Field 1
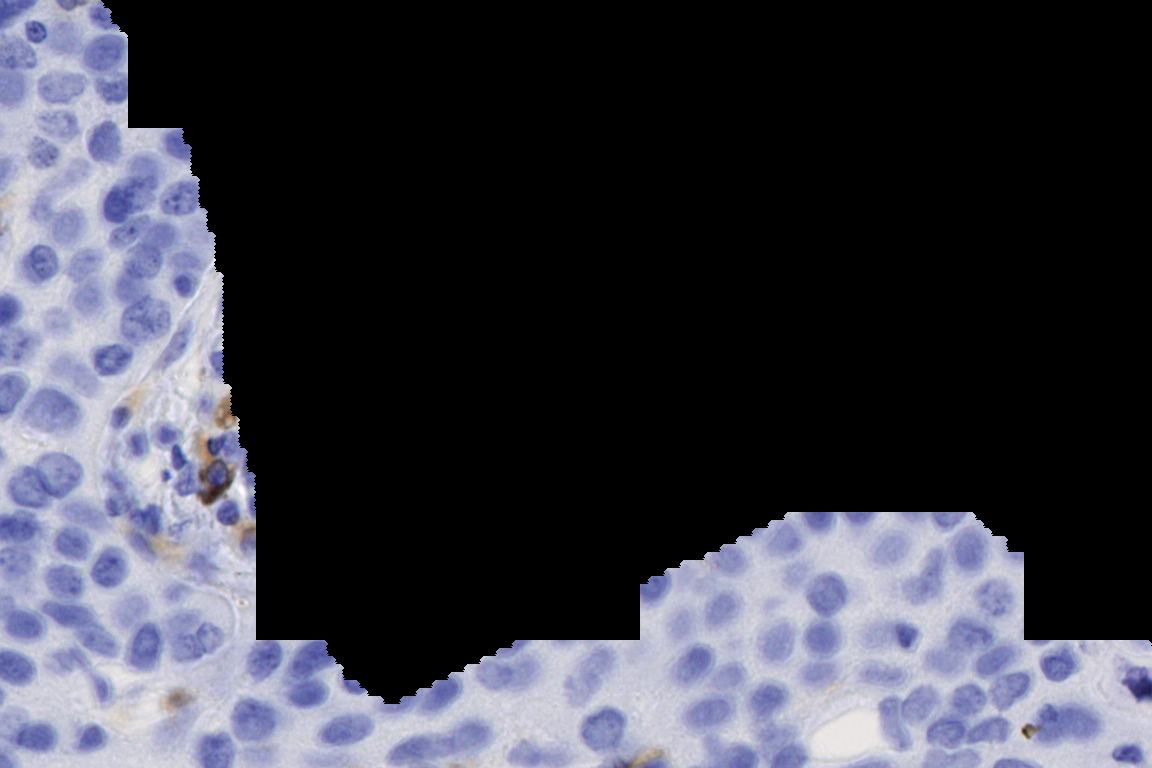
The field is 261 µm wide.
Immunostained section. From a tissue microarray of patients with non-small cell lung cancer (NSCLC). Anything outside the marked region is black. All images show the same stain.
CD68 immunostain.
This field shows tumor.
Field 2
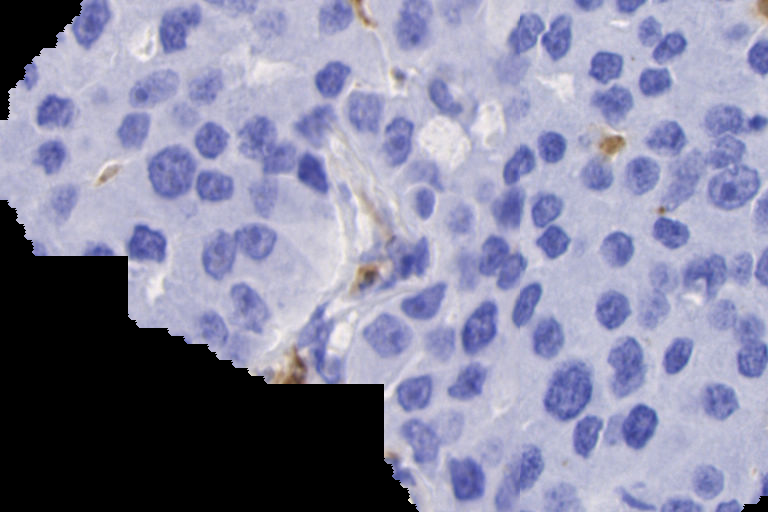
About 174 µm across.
Tissue type: tumor.
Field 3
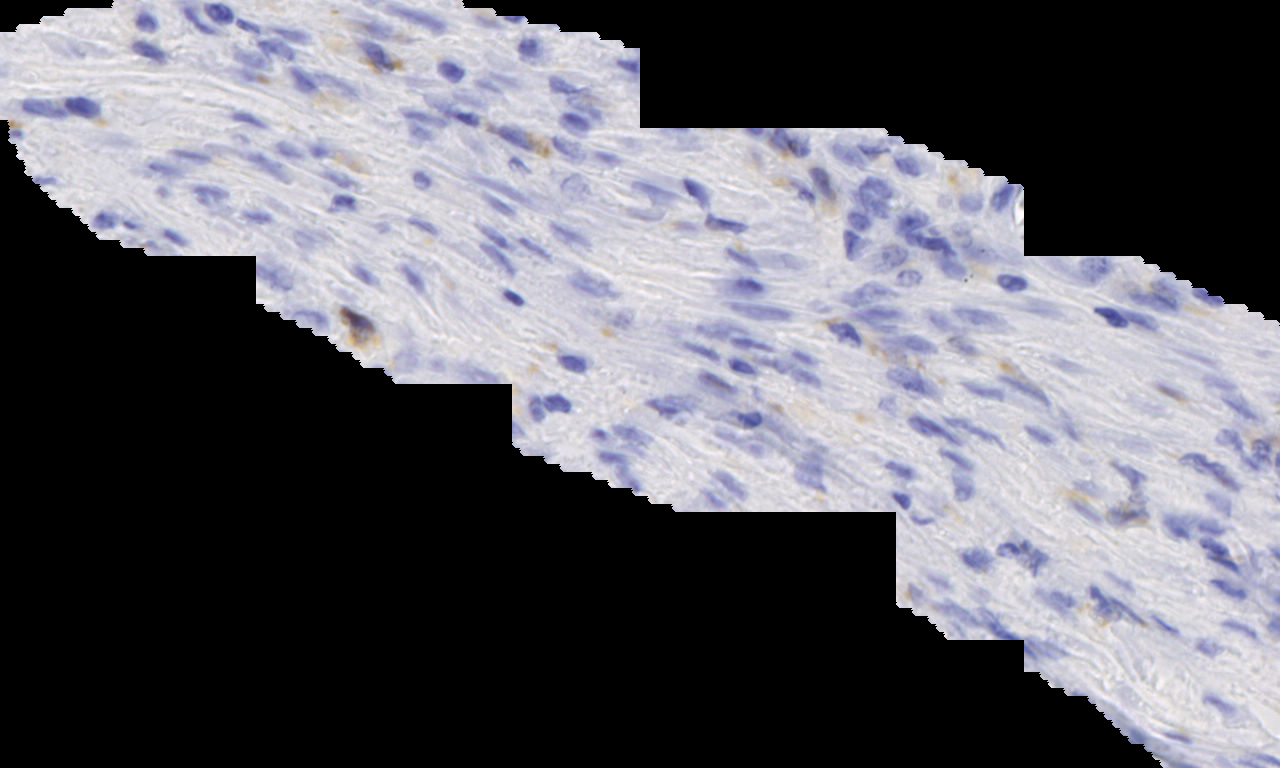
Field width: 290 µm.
Tissue type: stroma.